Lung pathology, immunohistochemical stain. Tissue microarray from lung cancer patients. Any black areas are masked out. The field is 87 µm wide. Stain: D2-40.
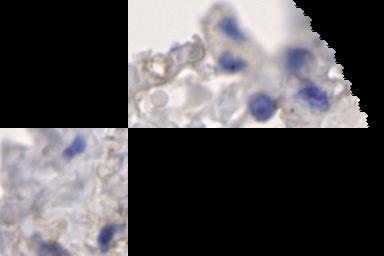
The field consists mainly of alveoli.